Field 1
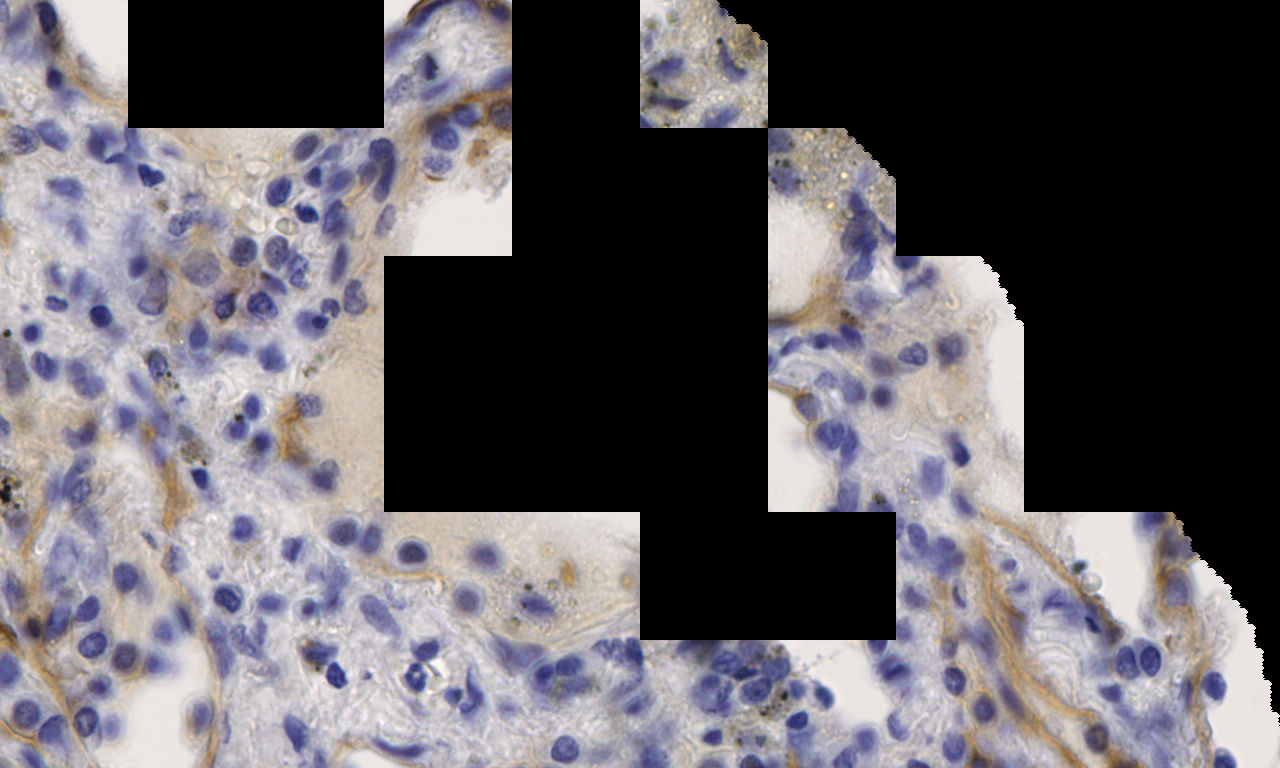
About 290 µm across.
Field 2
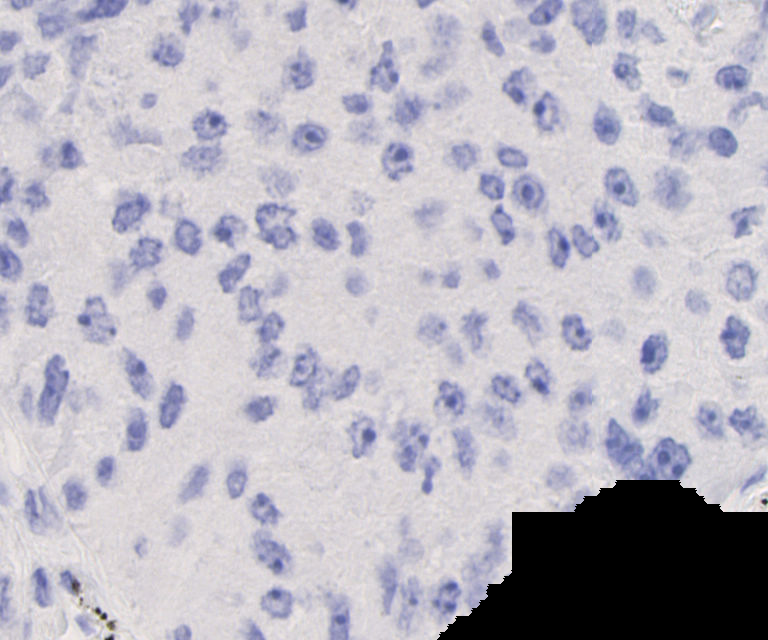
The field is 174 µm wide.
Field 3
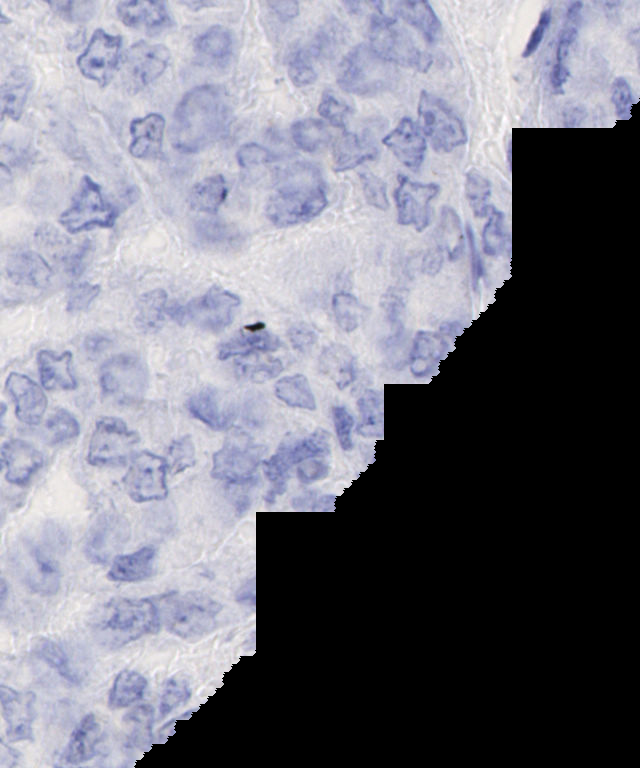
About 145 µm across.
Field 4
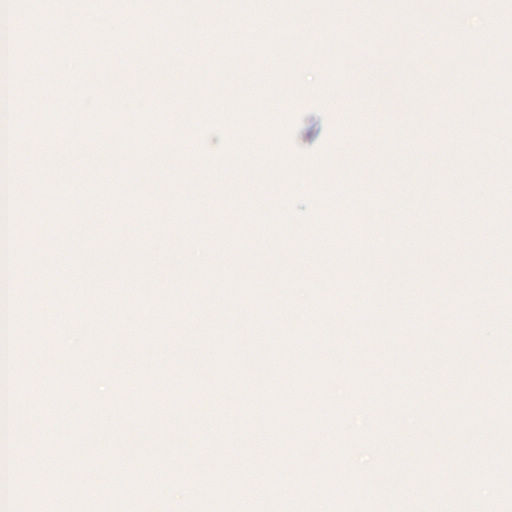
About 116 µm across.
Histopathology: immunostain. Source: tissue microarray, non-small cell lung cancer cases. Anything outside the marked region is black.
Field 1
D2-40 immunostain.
The field consists mainly of alveoli.
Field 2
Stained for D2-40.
Tissue type: tumor.
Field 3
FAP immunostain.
This field shows tumor.
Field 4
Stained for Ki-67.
Tissue type: background.